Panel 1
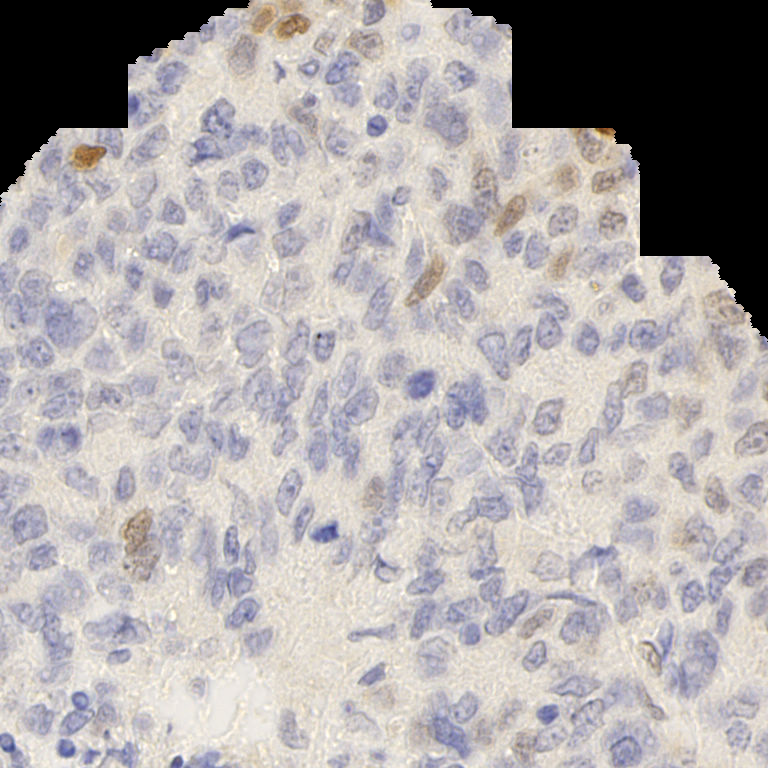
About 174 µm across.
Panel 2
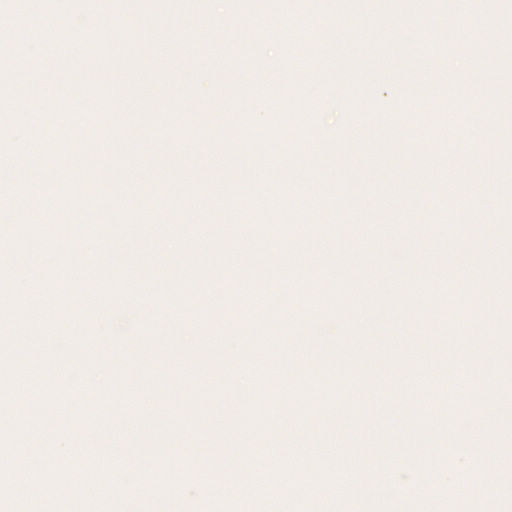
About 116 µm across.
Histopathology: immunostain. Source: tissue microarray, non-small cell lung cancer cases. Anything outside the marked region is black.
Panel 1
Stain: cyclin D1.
This field shows tumor cells.
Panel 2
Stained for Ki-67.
Tissue type: background.